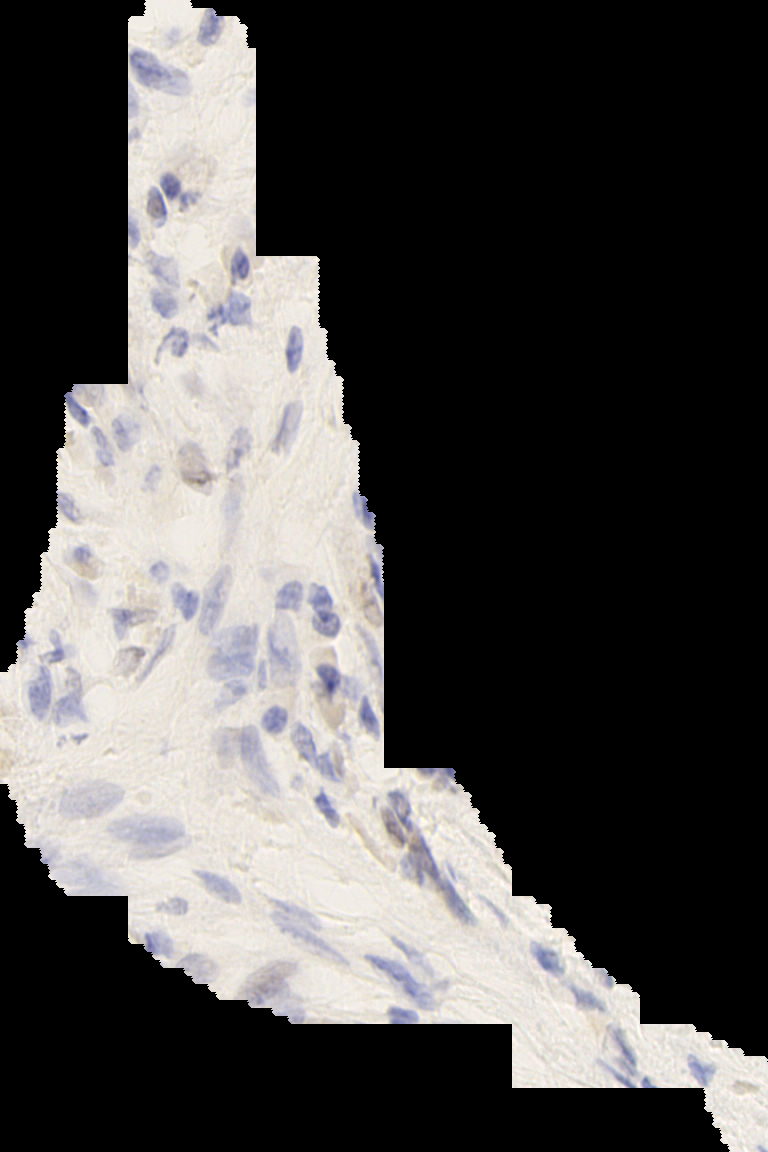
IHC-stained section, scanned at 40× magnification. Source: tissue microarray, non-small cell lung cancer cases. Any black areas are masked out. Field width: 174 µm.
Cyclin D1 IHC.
The field consists mainly of stromal tissue.